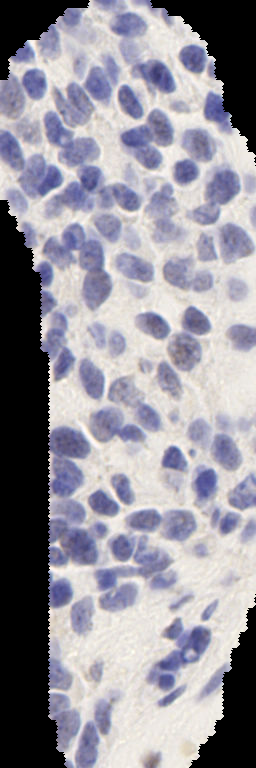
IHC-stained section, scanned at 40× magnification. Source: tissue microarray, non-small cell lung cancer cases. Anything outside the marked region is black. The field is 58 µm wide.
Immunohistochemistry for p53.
Predominantly tumor.